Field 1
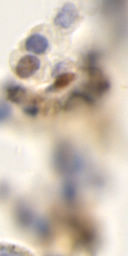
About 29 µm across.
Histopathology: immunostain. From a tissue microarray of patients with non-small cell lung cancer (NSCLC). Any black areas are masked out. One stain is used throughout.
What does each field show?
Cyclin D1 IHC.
Alveolar tissue.
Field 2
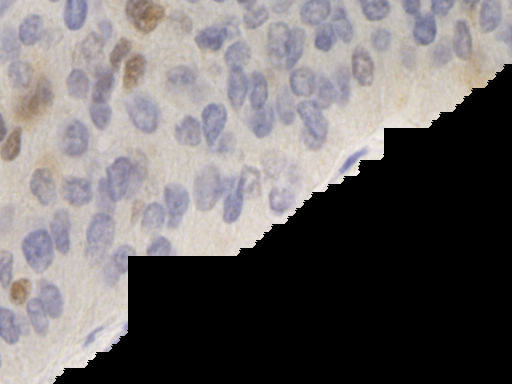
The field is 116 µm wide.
Tumor cells.
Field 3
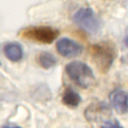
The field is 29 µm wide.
Alveolar tissue.
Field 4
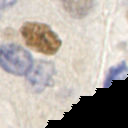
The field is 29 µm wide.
Tumor cells.
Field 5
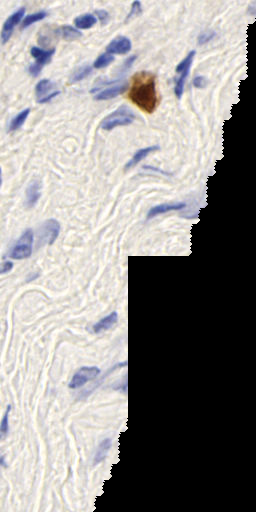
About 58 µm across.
Stromal tissue.
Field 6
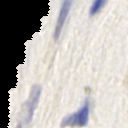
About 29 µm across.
Stromal tissue.